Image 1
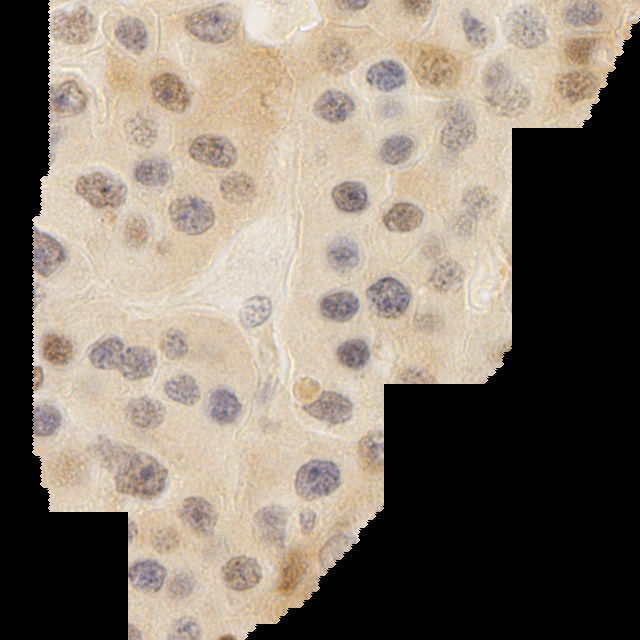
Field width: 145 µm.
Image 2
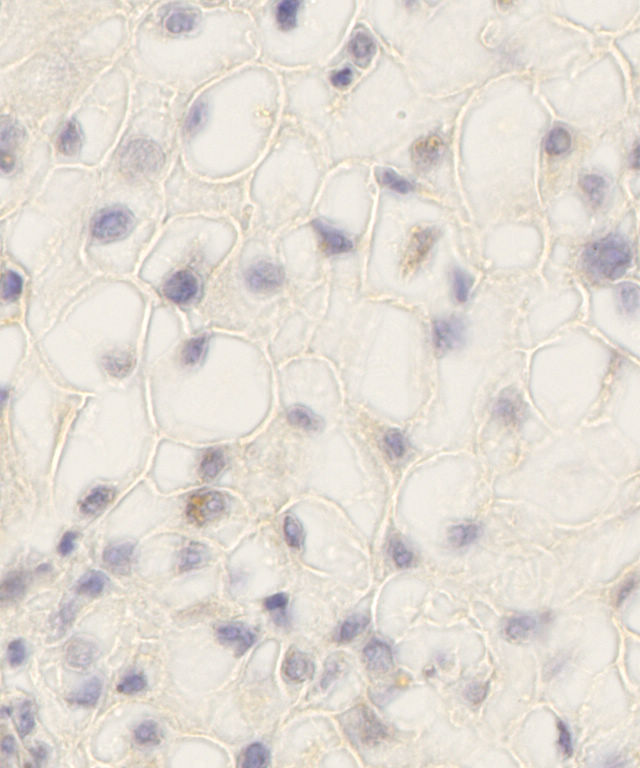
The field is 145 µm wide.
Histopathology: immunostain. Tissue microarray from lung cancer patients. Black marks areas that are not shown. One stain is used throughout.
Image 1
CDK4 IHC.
{"tissue": "tumor"}
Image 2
{"tissue": "tumor"}